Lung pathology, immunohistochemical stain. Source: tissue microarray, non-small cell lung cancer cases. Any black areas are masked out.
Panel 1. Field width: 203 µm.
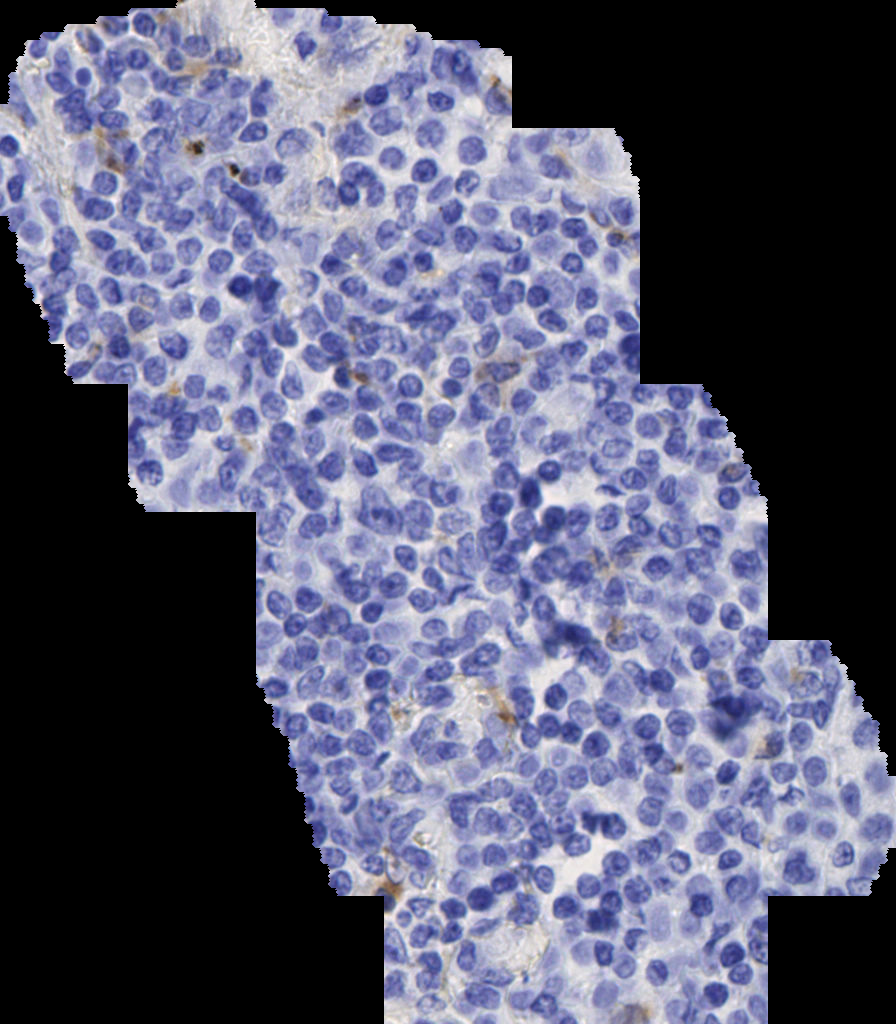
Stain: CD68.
The field consists mainly of immune cells.
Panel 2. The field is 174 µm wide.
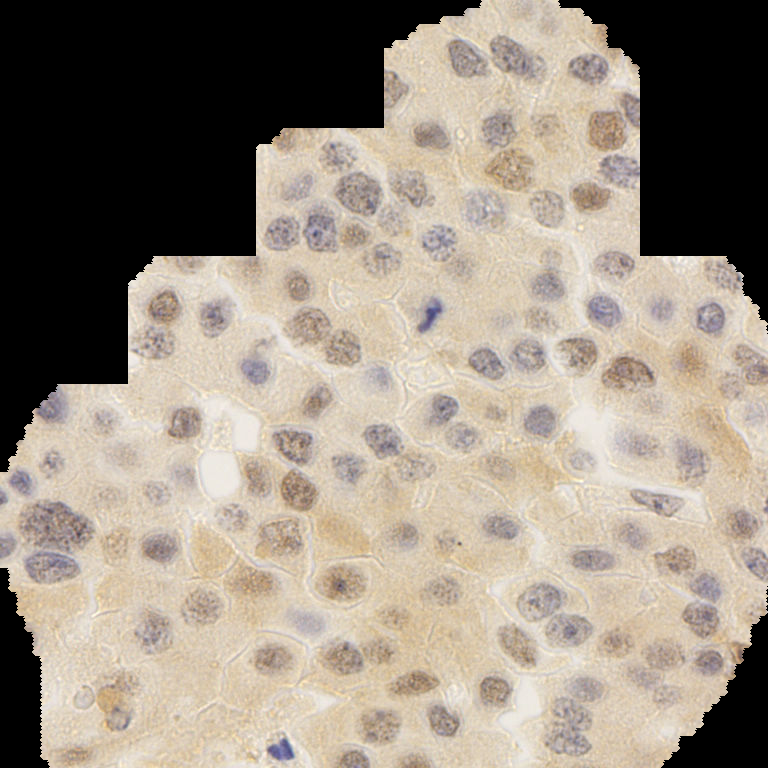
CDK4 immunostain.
Predominantly tumor.
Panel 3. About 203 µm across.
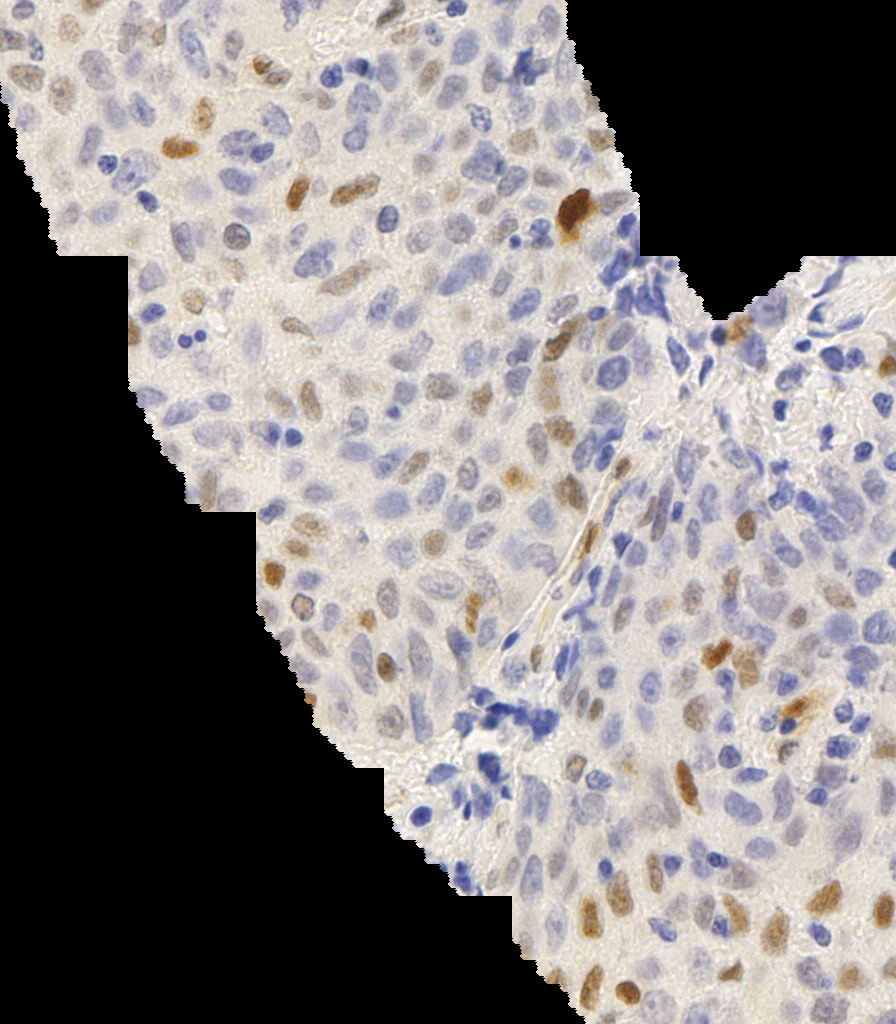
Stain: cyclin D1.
Predominantly tumor.